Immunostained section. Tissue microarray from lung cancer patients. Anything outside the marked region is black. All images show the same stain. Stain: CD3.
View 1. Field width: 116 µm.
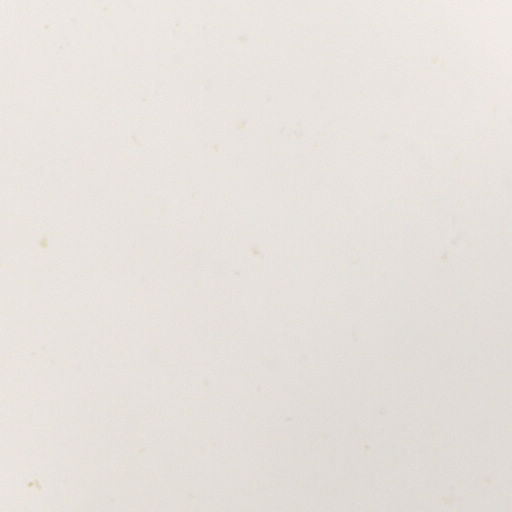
{"tissue": "background"}
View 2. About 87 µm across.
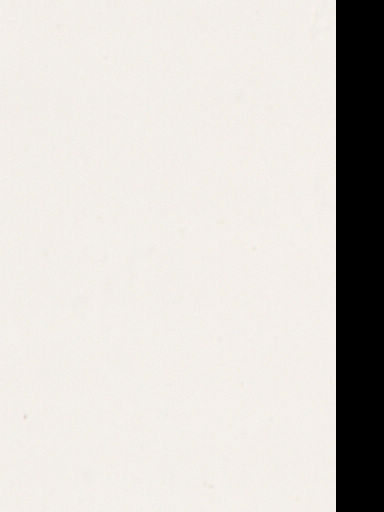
{"tissue": "background"}